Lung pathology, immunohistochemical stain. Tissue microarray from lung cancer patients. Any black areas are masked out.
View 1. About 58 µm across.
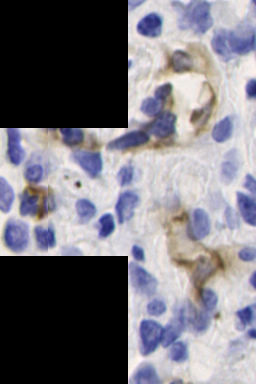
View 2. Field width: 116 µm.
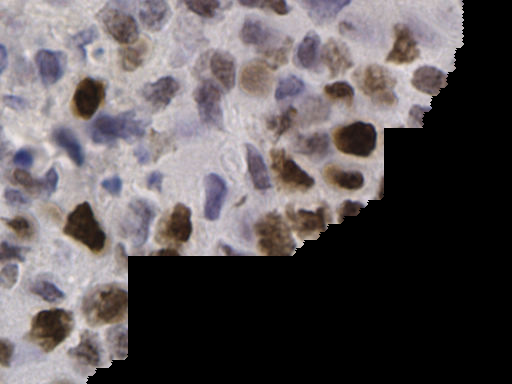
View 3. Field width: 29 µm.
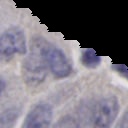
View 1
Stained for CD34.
This field shows alveolar tissue.
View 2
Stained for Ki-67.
Tumor tissue.
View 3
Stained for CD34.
Tissue type: tumor tissue.